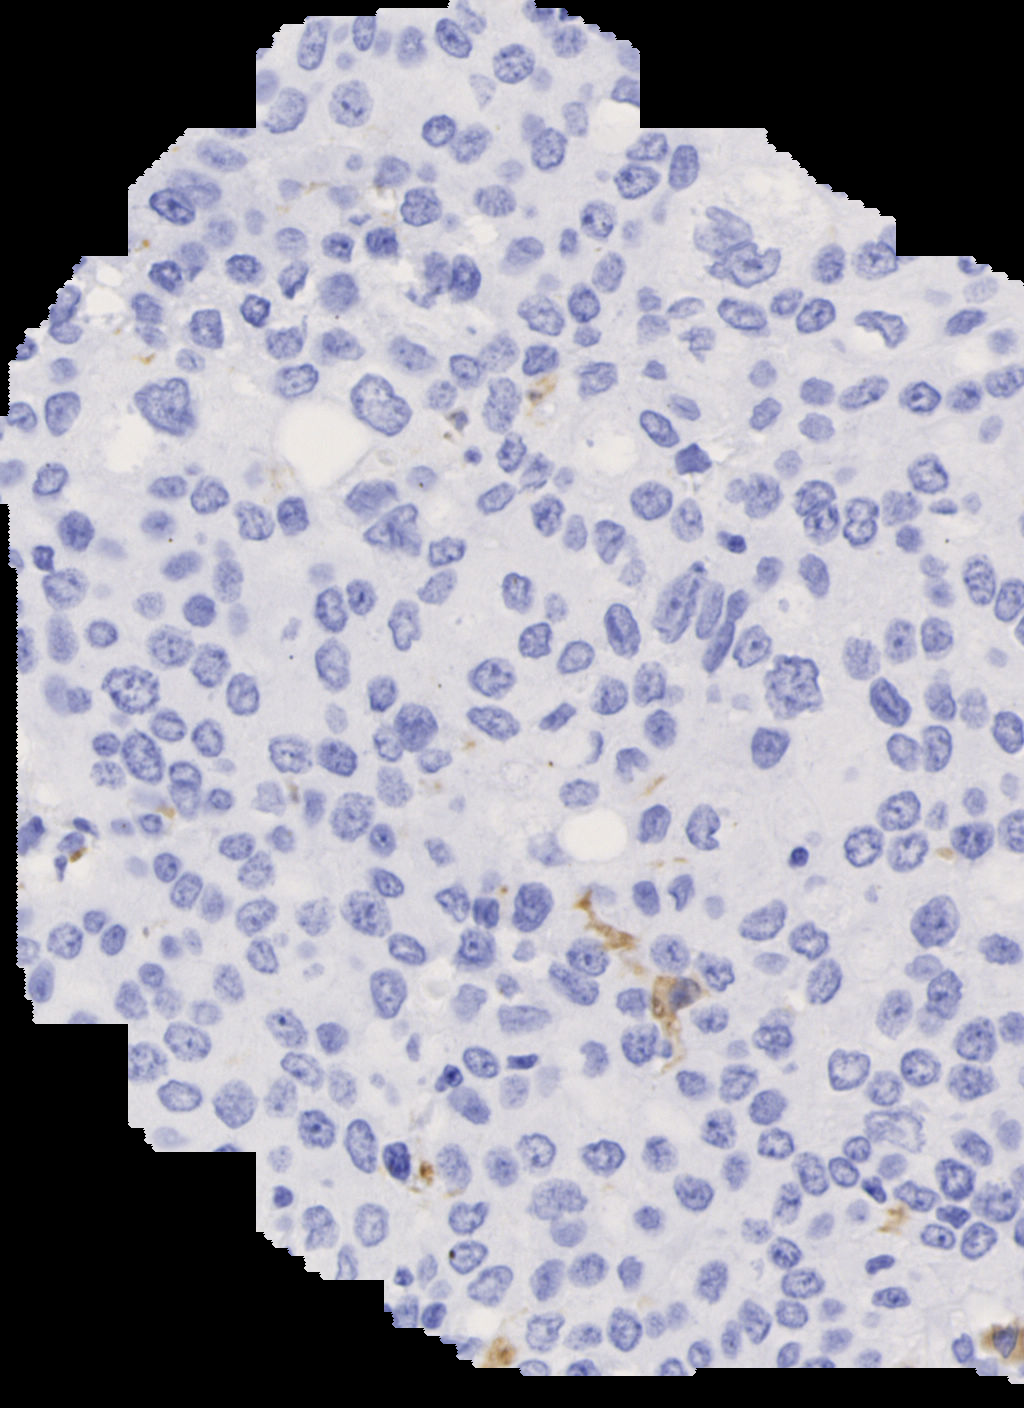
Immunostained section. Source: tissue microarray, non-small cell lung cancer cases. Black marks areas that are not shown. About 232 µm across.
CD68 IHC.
{"tissue": "tumor"}